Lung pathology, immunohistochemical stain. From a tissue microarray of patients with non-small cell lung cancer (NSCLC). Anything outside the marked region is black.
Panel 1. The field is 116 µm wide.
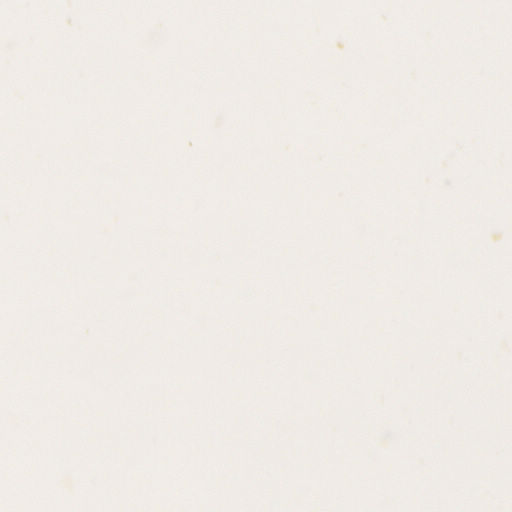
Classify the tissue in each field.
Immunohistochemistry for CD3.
Background.
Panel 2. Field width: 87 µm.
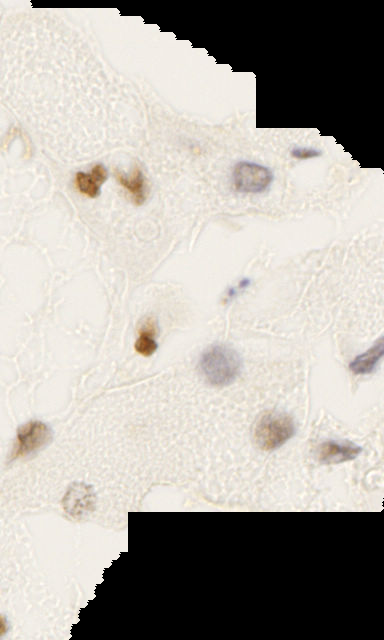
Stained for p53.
Tumor cells.
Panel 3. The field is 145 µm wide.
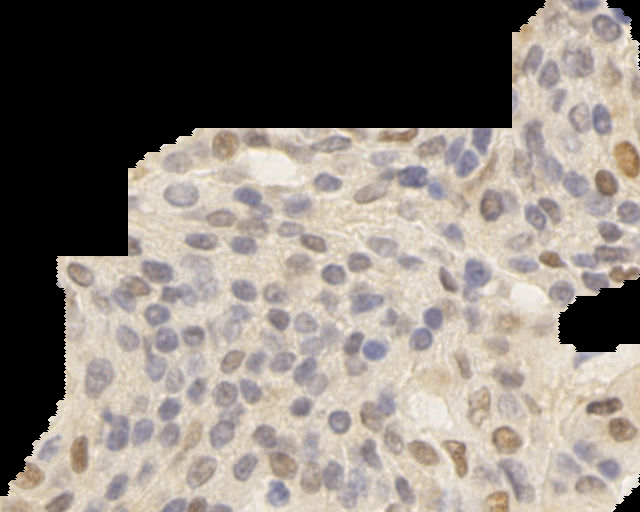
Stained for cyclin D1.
Tumor cells.